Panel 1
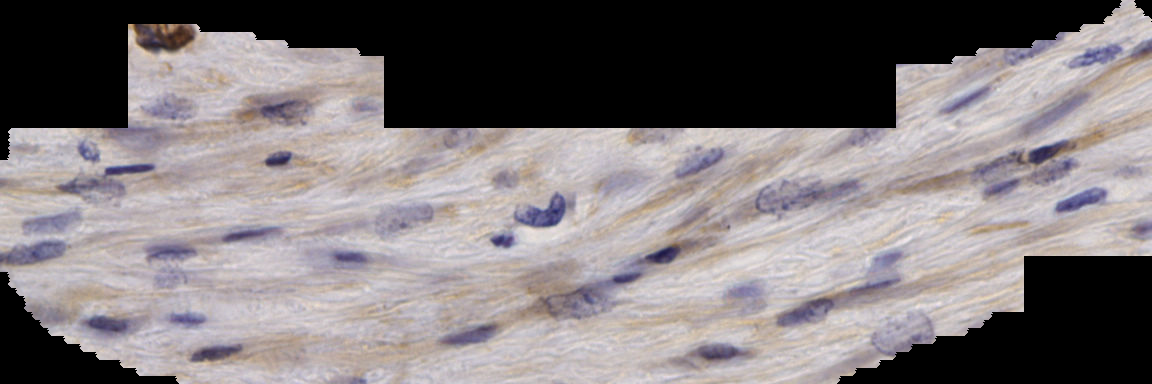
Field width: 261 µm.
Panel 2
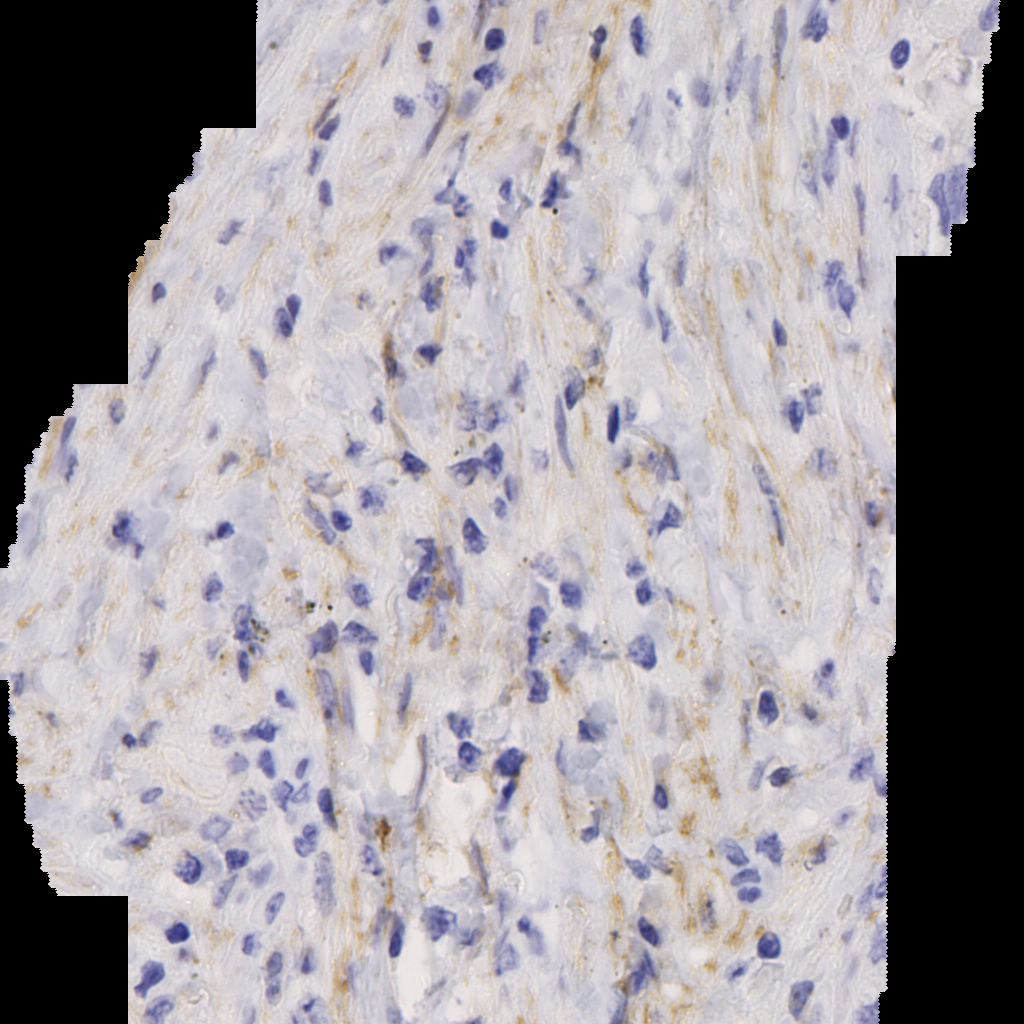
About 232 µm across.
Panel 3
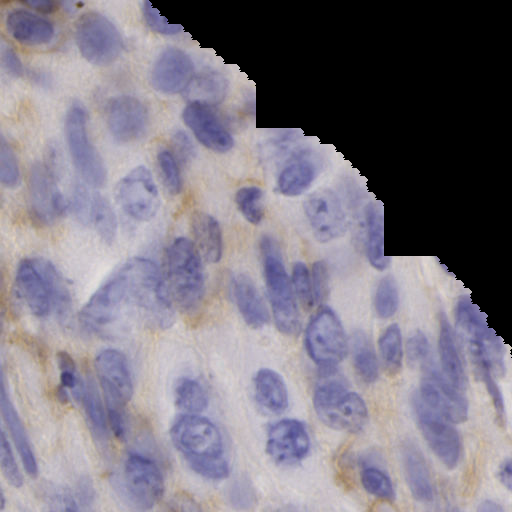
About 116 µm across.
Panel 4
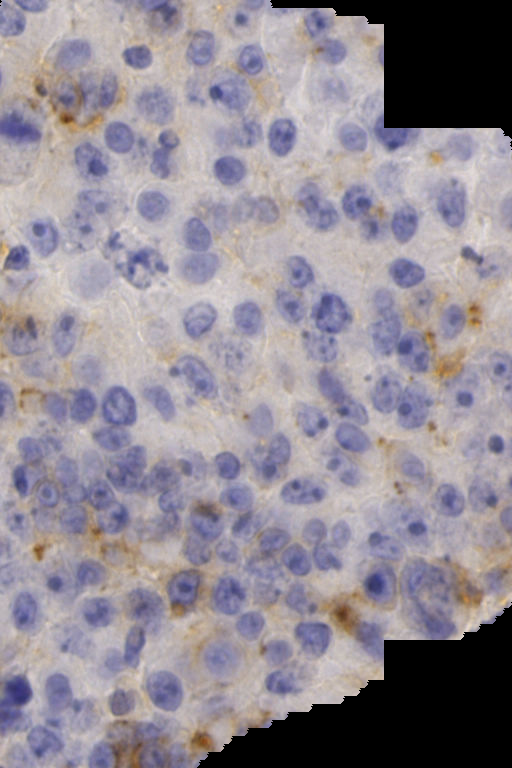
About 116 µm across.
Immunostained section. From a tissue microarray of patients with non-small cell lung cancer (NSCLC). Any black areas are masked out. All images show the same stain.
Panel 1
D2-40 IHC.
This field shows stroma.
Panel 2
Stroma.
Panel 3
Tumor.
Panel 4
The field consists mainly of tumor.